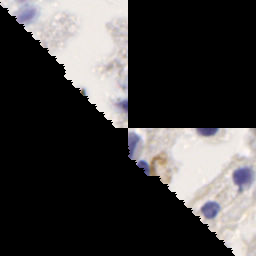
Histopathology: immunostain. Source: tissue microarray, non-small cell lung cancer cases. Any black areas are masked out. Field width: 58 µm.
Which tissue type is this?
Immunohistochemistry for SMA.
Alveolar tissue.